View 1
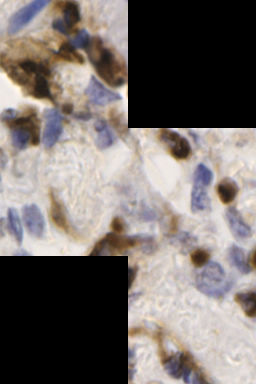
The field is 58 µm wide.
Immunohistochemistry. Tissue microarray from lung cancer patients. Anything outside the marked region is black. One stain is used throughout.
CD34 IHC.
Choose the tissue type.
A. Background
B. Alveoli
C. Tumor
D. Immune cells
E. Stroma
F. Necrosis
B. Alveoli
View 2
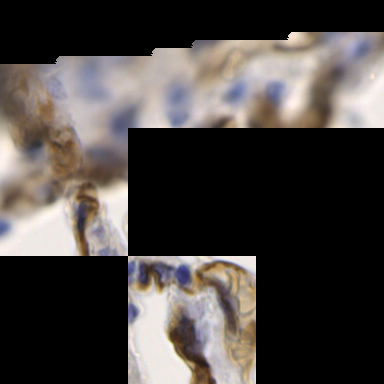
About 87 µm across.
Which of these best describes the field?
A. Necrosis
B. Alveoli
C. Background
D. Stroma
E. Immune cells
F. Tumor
B. Alveoli